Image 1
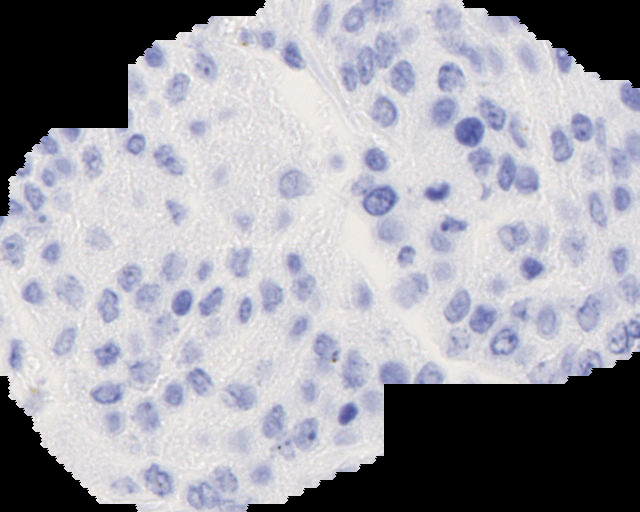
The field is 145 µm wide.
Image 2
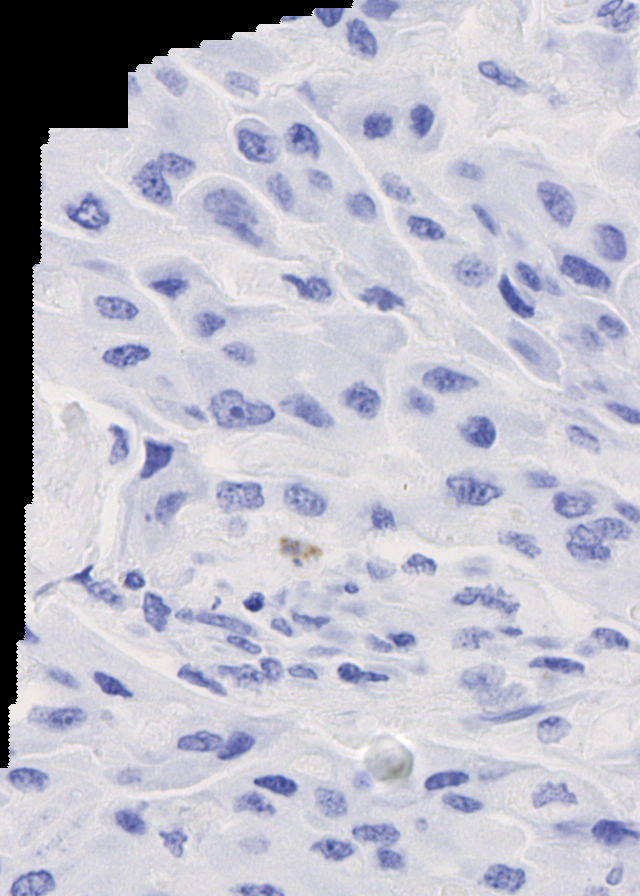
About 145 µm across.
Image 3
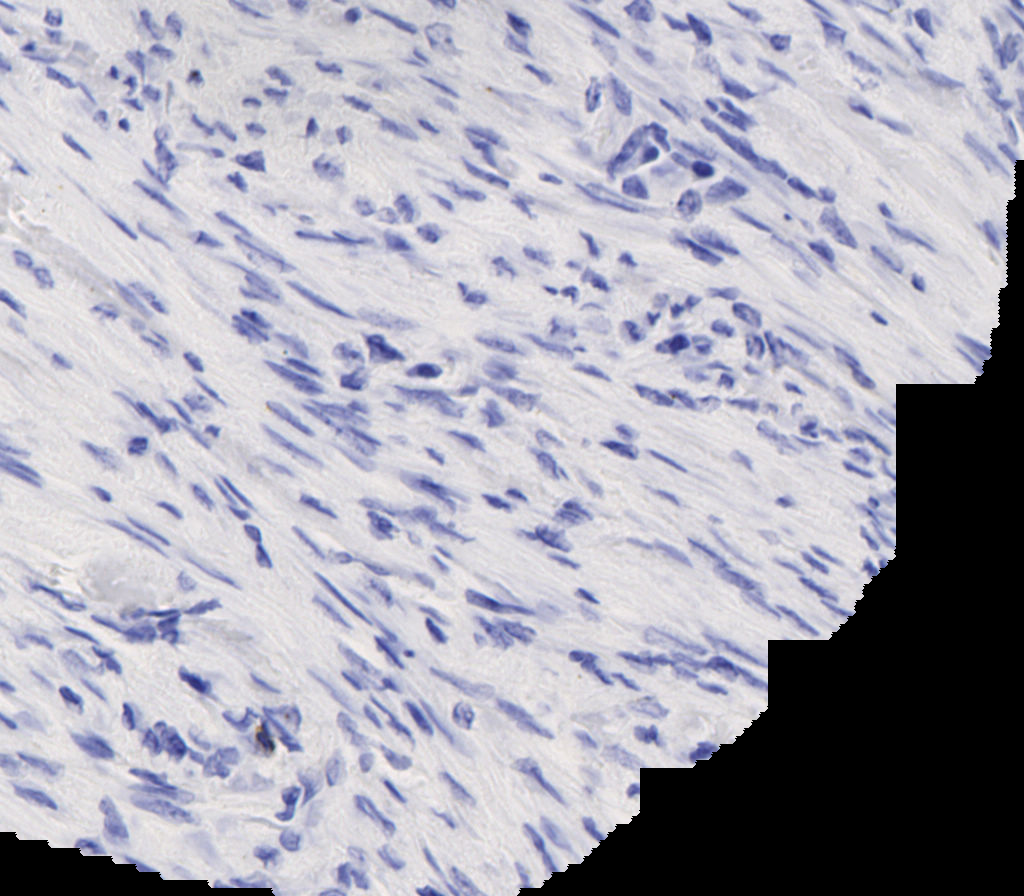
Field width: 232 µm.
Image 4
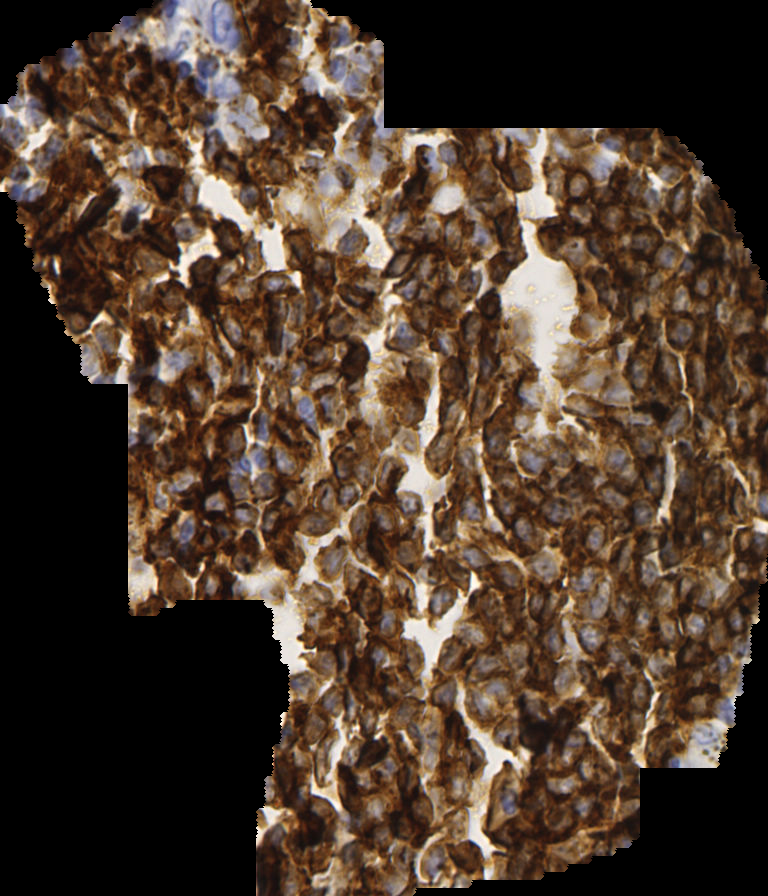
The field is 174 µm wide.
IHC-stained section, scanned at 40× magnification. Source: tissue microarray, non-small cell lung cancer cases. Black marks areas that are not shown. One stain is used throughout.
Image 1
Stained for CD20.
Tissue type: tumor cells.
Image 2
Tumor cells.
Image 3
This field shows stromal tissue.
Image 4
The field consists mainly of immune cells.